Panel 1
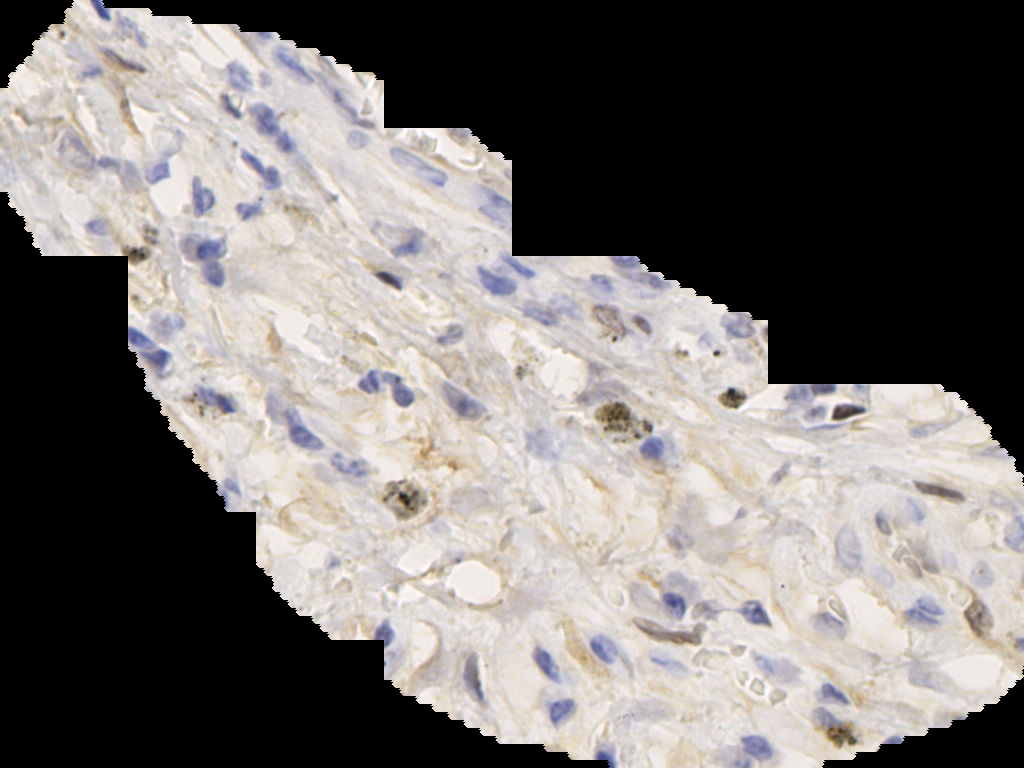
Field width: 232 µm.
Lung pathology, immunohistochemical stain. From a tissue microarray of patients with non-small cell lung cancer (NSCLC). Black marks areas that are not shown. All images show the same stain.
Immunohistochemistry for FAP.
{"tissue": "stroma"}
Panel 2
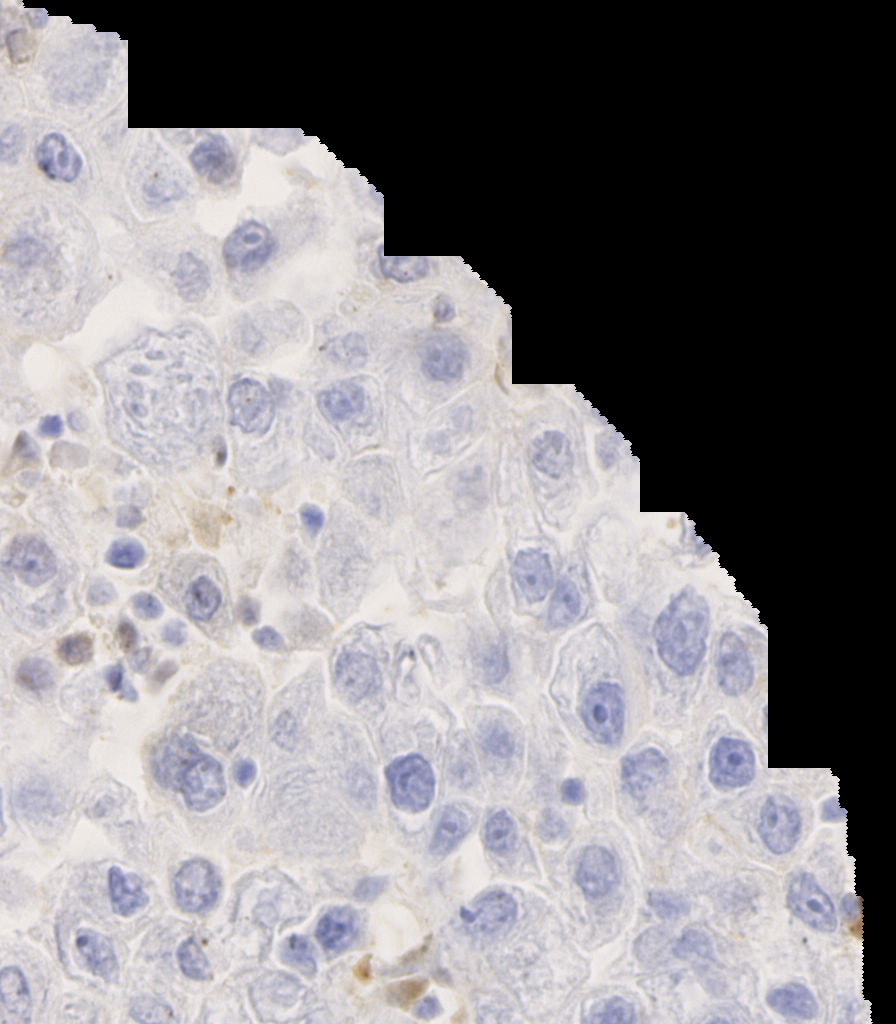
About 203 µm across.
{"tissue": "tumor"}
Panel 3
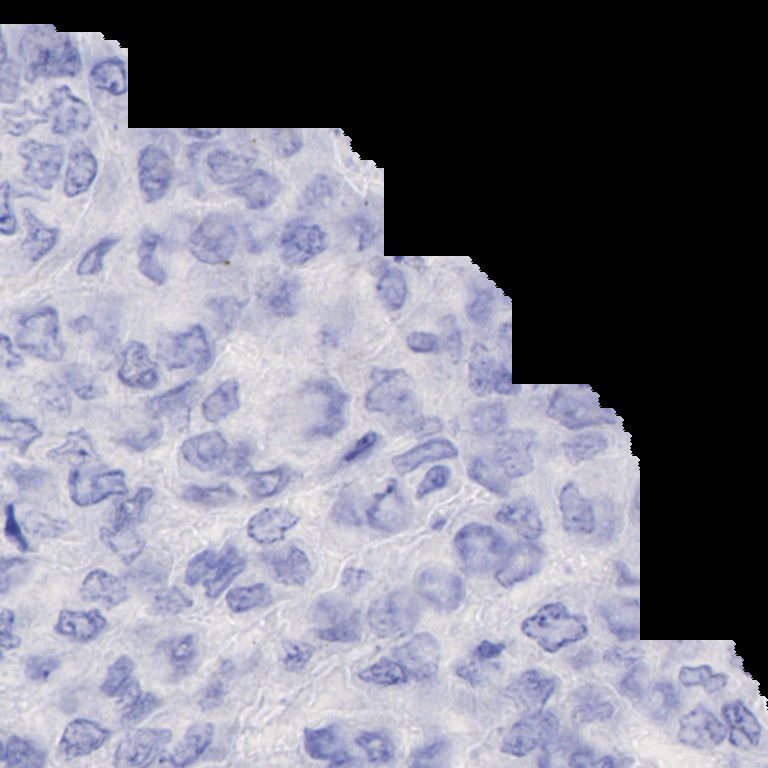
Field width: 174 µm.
{"tissue": "tumor"}